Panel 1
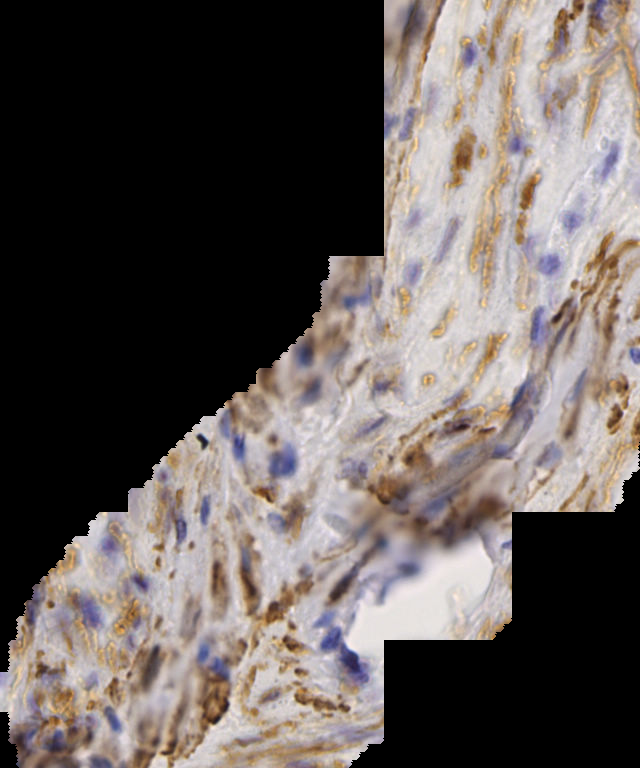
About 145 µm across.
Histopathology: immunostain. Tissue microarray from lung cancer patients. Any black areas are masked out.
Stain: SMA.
Stroma.
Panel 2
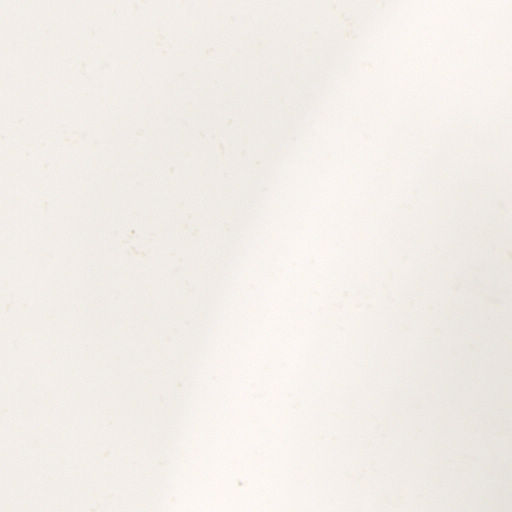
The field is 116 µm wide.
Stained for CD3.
Background.